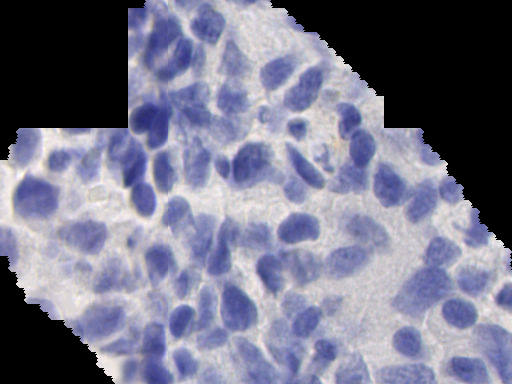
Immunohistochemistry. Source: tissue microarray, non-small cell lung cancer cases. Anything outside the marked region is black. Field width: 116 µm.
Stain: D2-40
Tissue: tumor